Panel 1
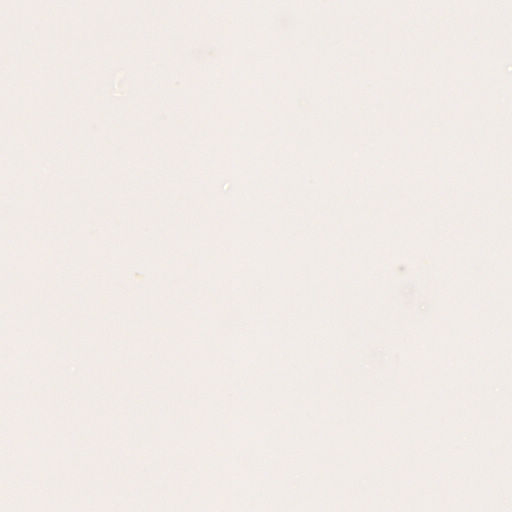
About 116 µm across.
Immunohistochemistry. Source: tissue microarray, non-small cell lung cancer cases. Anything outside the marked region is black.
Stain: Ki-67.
Background.
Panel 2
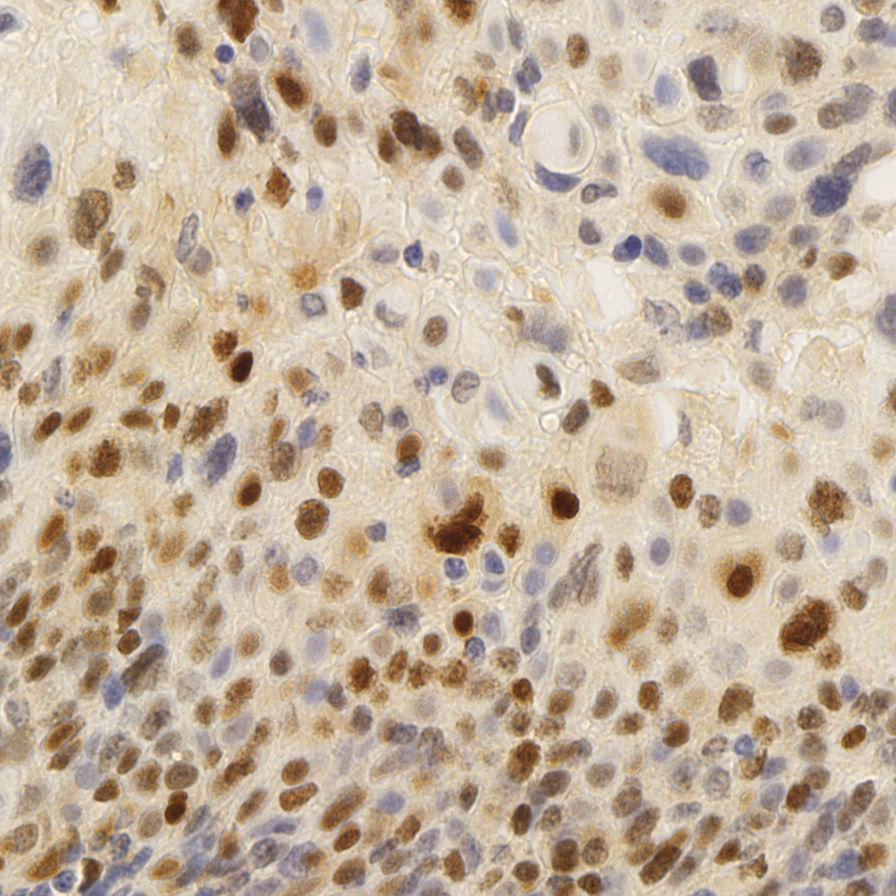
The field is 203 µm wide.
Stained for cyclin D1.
This field shows tumor tissue.
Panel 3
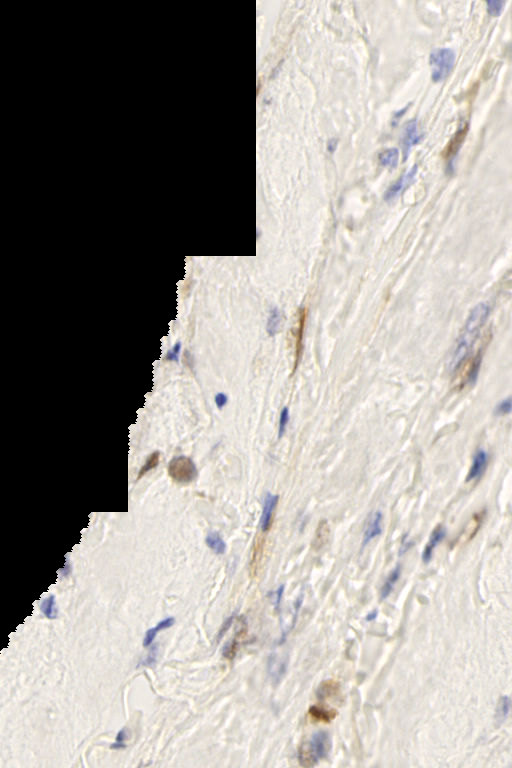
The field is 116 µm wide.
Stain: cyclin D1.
Stroma.